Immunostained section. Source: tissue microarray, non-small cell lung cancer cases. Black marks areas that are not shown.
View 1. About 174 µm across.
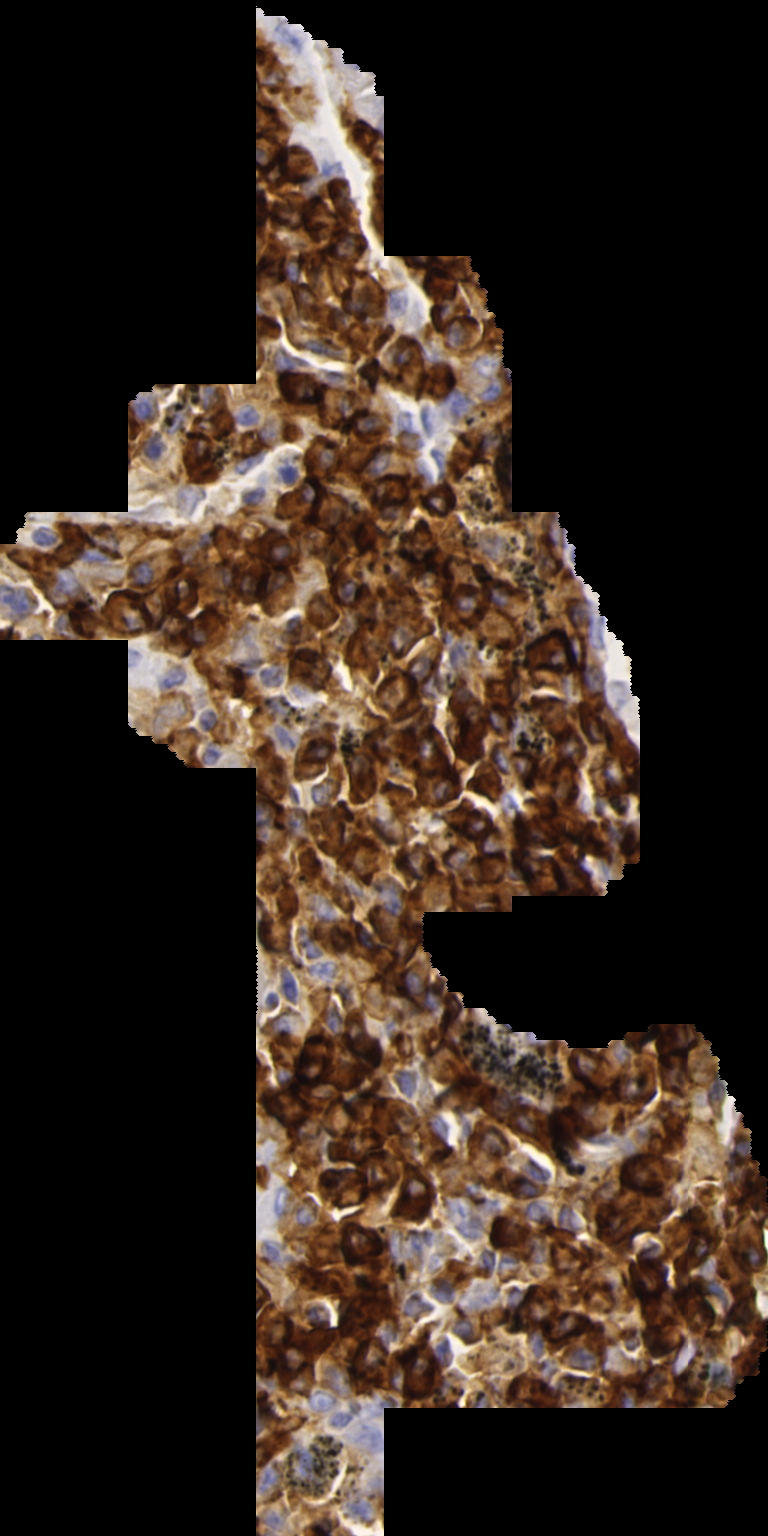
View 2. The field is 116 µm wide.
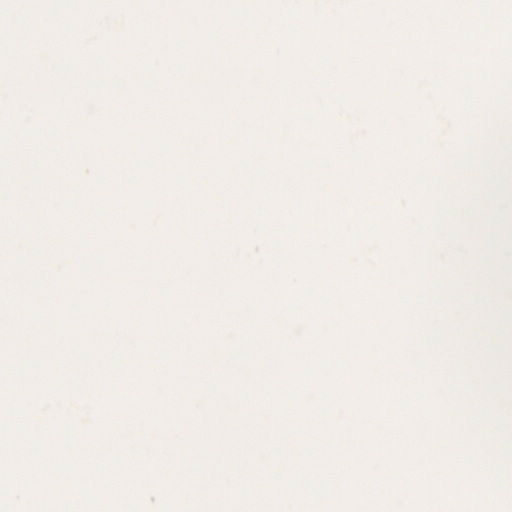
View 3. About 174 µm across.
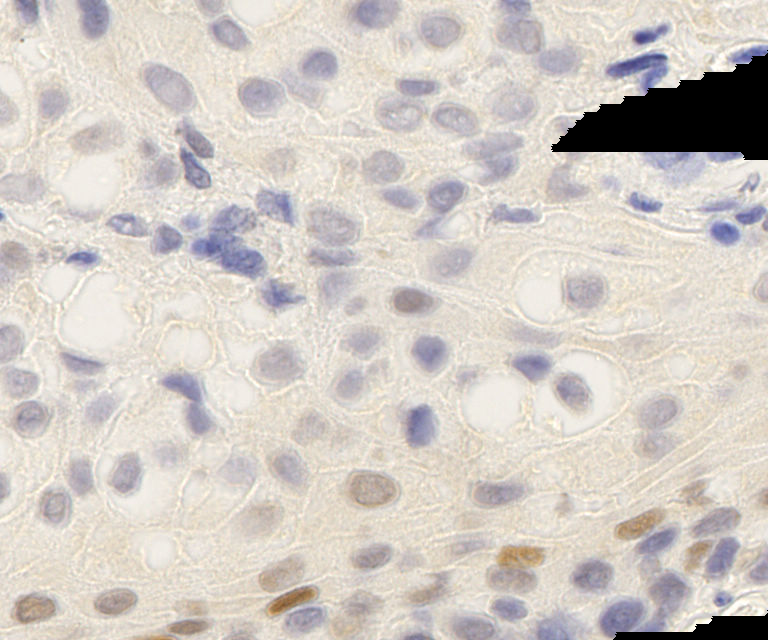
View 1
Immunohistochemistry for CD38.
Tissue type: immune cells.
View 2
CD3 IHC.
Labeled "background".
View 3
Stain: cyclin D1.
Predominantly tumor cells.